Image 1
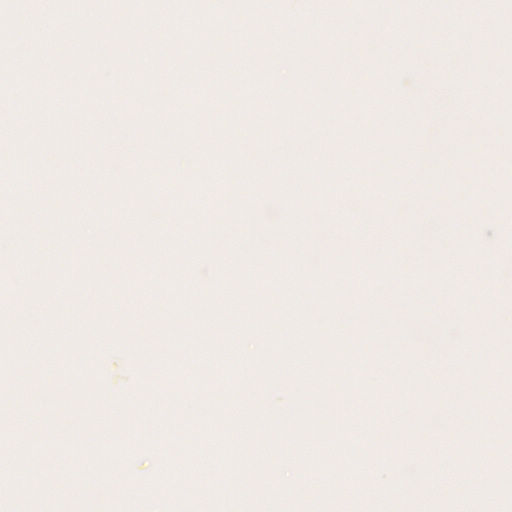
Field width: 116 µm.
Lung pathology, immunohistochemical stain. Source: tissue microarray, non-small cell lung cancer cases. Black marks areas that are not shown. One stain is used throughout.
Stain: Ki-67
Tissue: background
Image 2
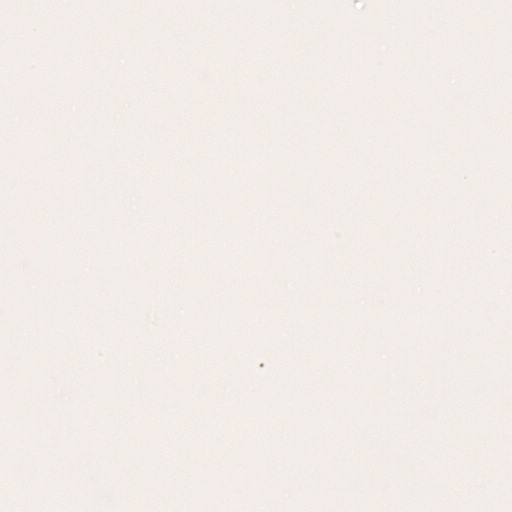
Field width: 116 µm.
Tissue: background